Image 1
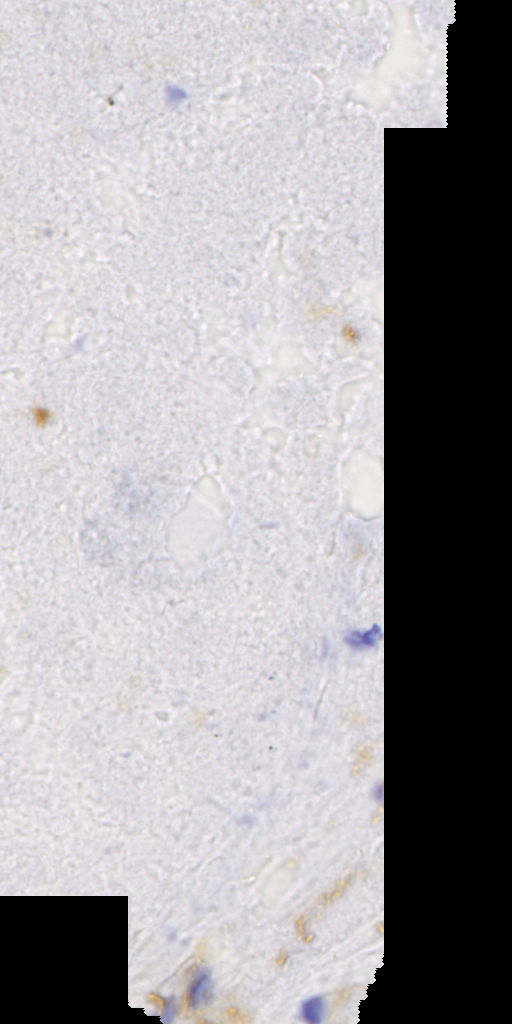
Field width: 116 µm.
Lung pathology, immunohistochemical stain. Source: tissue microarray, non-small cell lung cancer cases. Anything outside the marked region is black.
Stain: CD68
Tissue: necrosis
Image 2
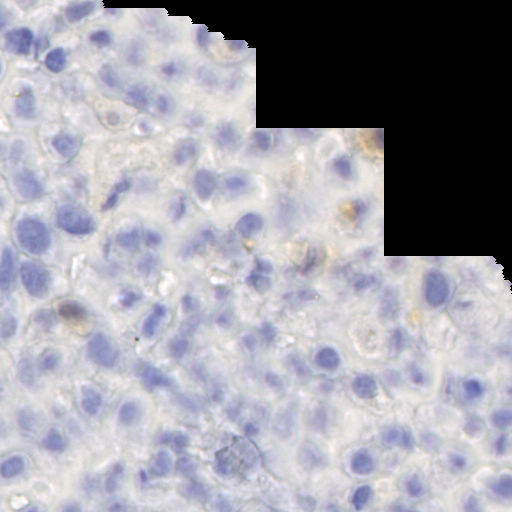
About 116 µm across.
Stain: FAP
Tissue: tumor
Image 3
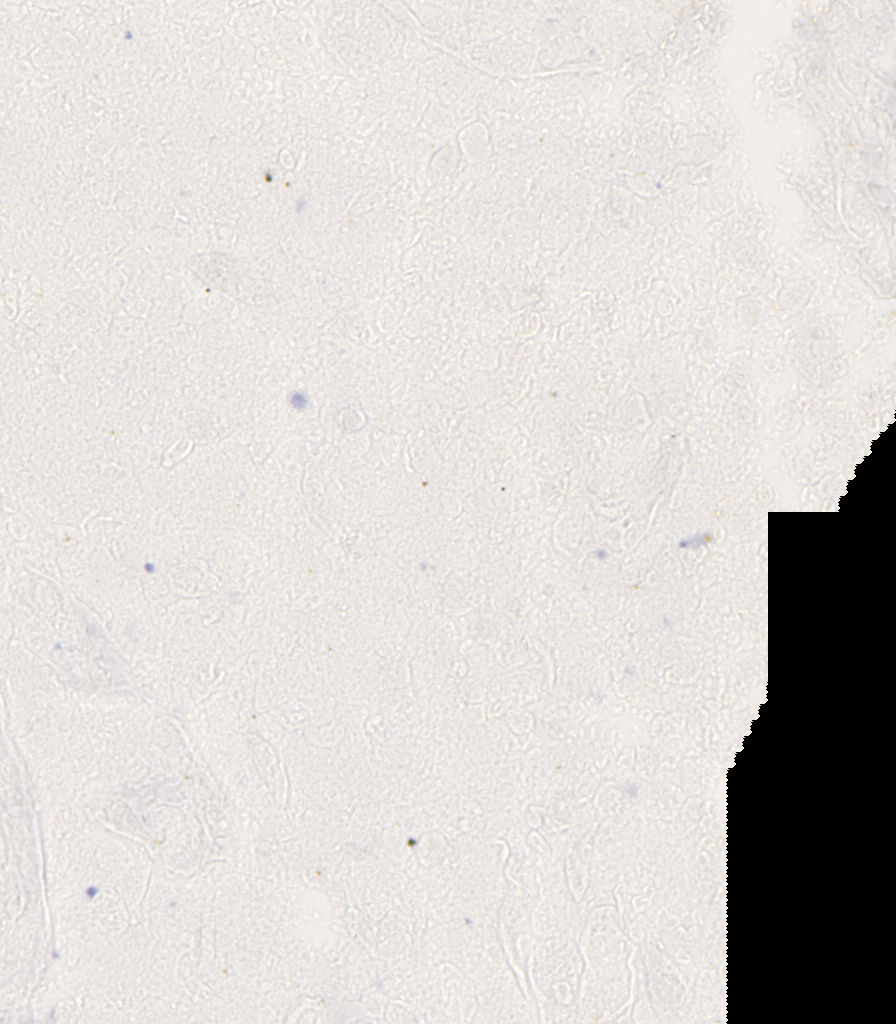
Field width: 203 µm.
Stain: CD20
Tissue: necrosis